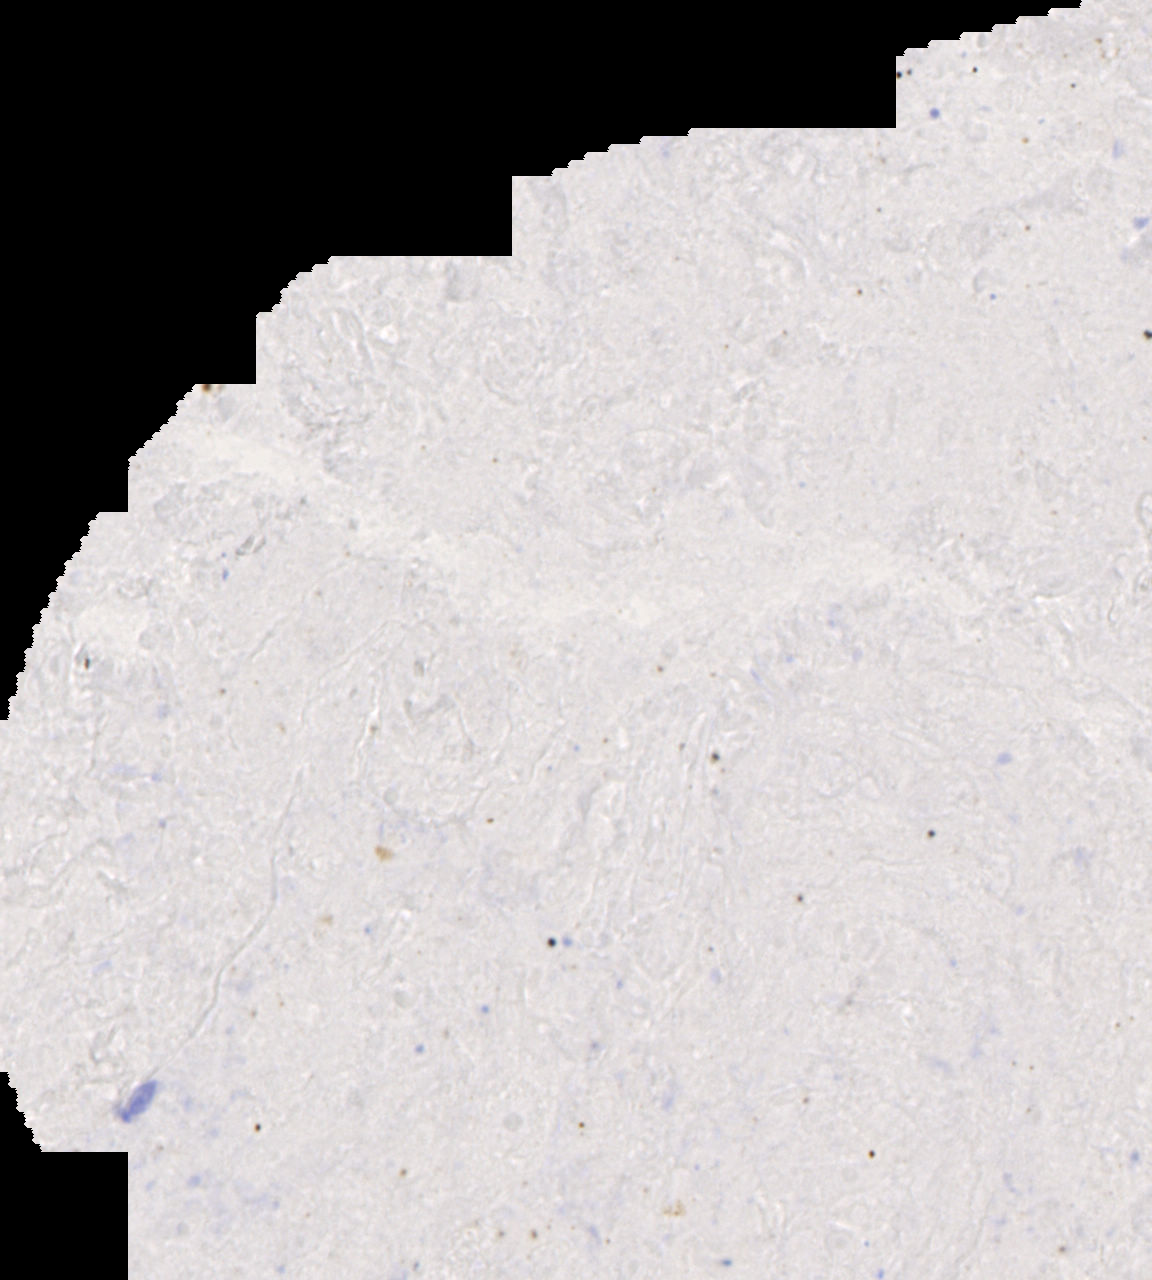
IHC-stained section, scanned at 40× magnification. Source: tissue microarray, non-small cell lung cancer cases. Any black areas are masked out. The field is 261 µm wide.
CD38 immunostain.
This field shows necrosis.